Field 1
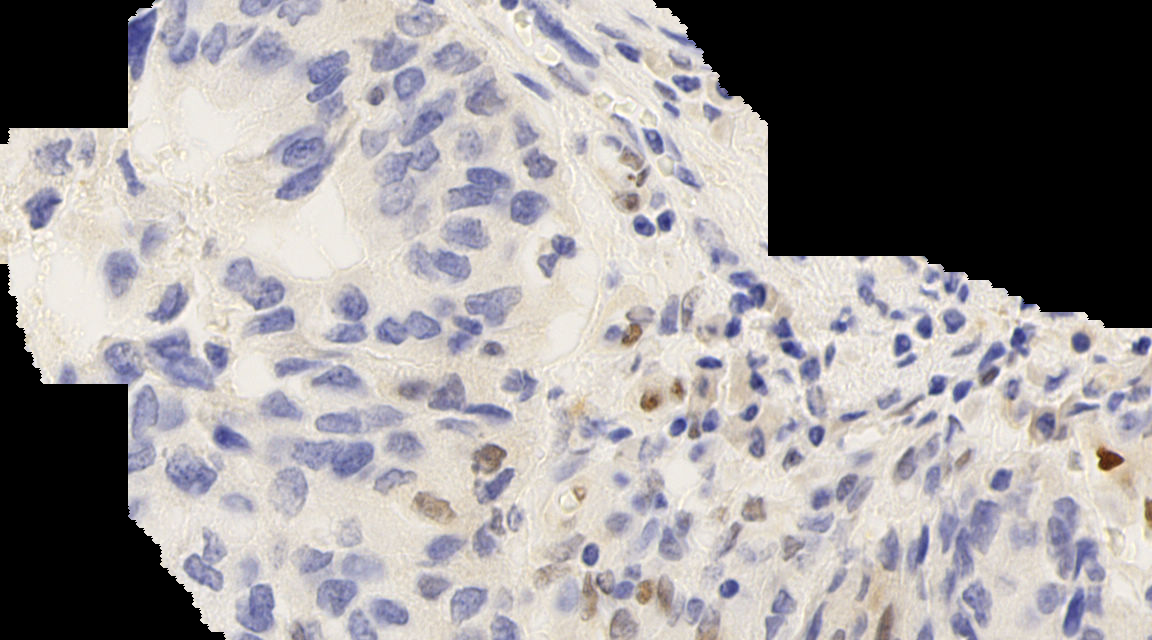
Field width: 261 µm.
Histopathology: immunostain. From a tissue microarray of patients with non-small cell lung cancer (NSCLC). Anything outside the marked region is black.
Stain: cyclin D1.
This field shows tumor.
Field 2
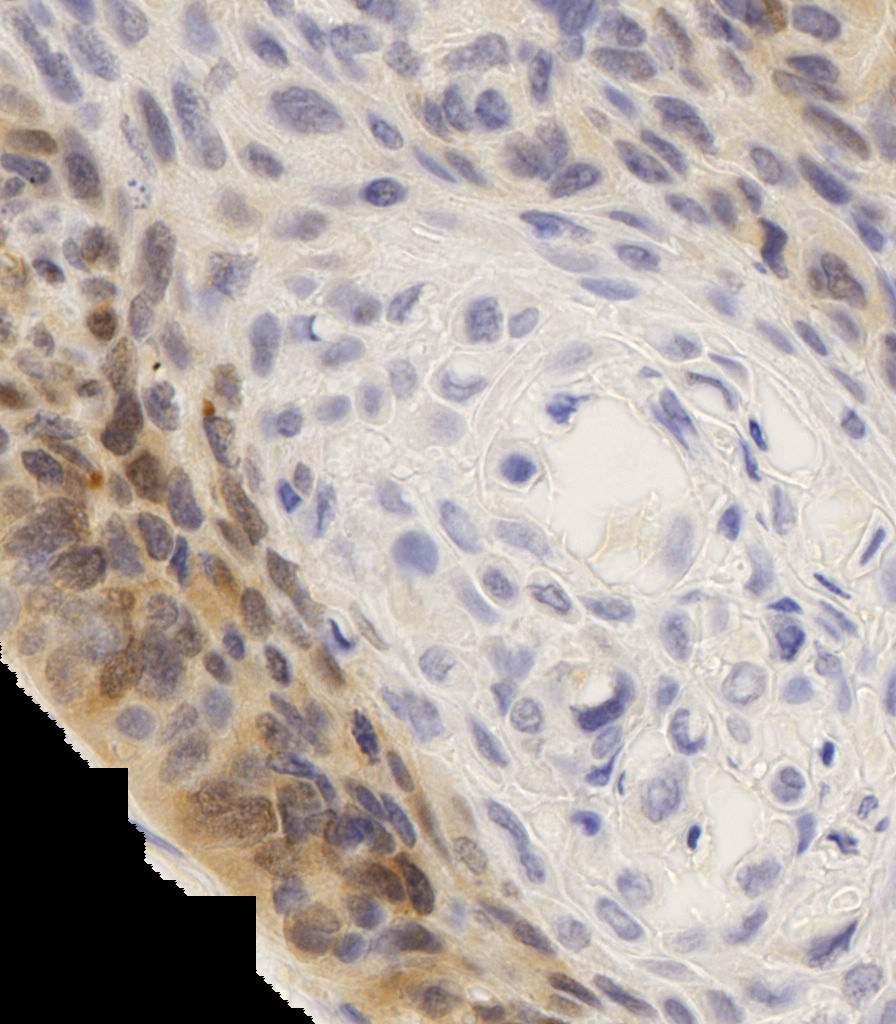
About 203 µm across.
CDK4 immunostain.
Predominantly tumor.
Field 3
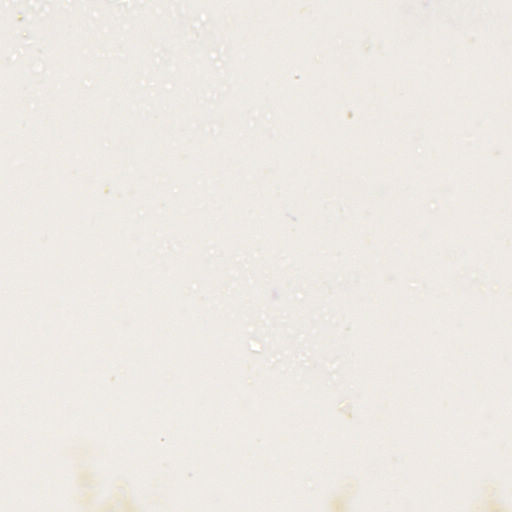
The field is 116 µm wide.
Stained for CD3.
Tissue type: background.
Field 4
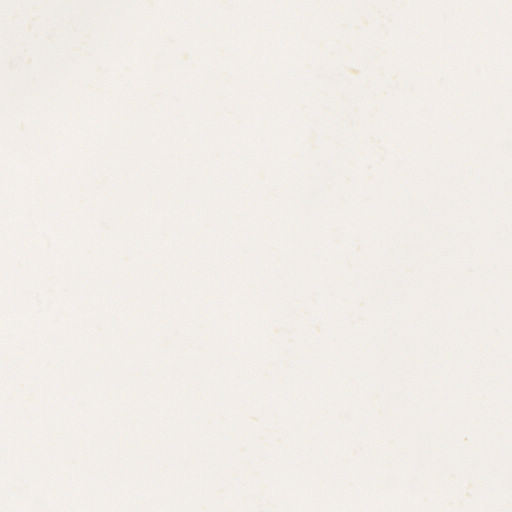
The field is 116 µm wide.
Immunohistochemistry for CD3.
Background.